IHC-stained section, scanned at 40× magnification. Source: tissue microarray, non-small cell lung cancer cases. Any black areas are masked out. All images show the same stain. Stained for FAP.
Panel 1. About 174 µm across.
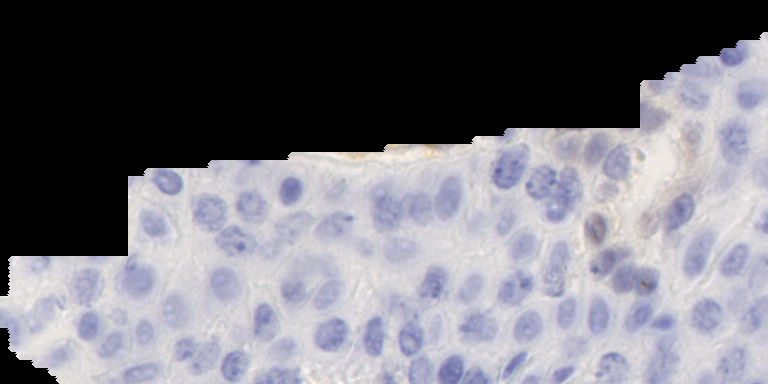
Tumor cells.
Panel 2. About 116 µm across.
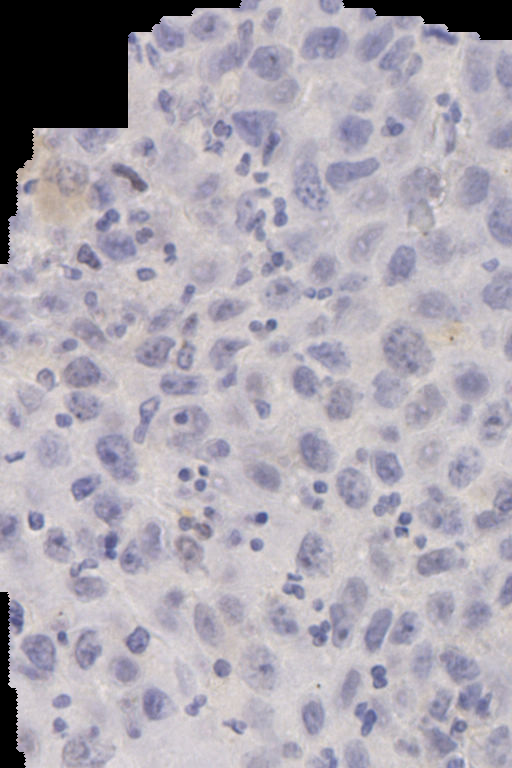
Predominantly tumor cells.
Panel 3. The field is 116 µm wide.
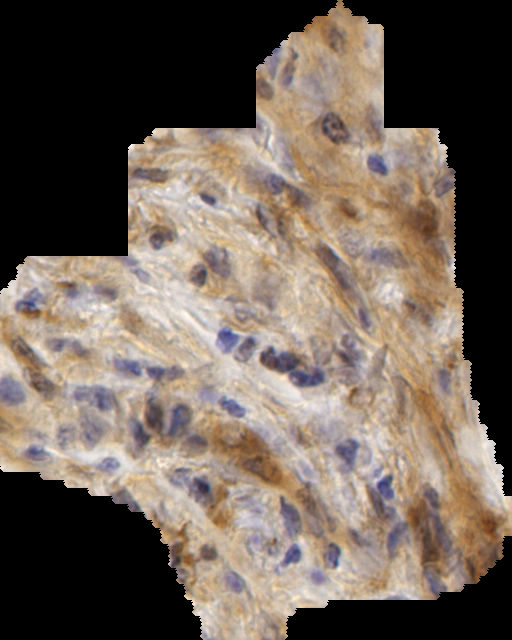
This field shows stroma.
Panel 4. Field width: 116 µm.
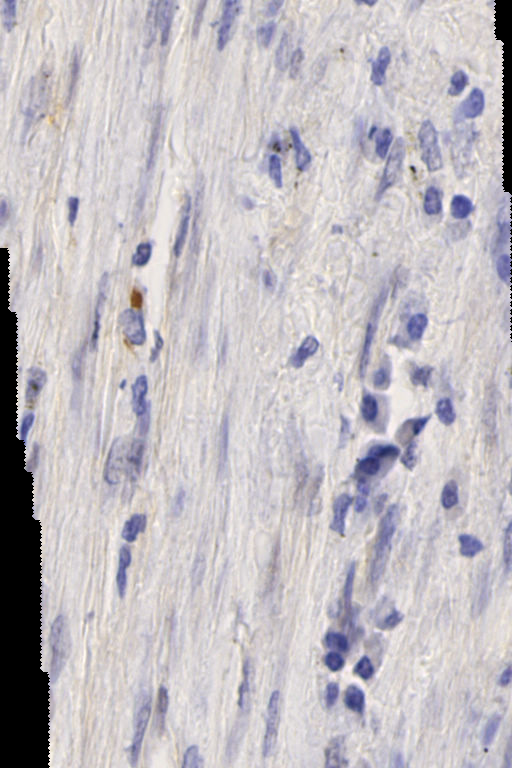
Stroma.
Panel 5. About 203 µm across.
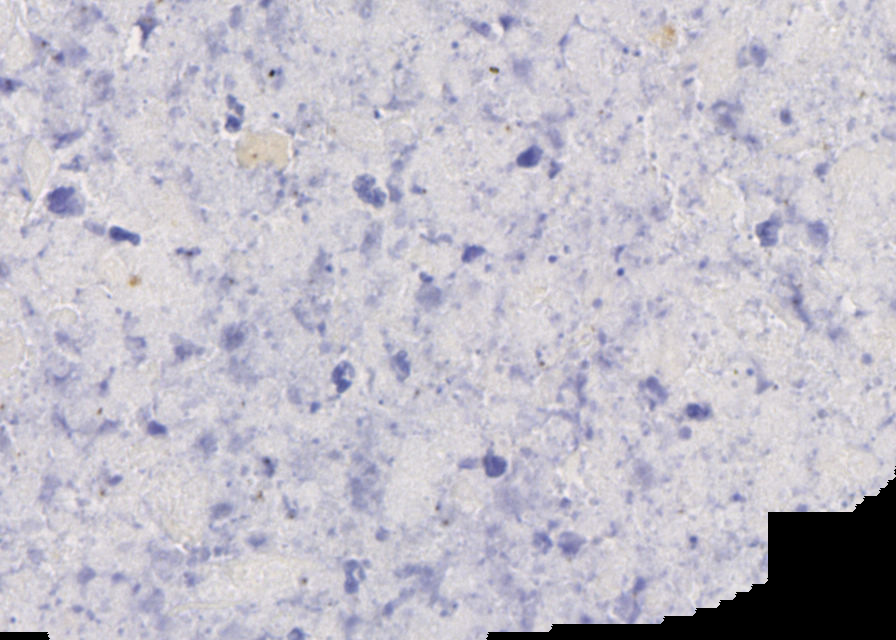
The region was marked as necrosis.
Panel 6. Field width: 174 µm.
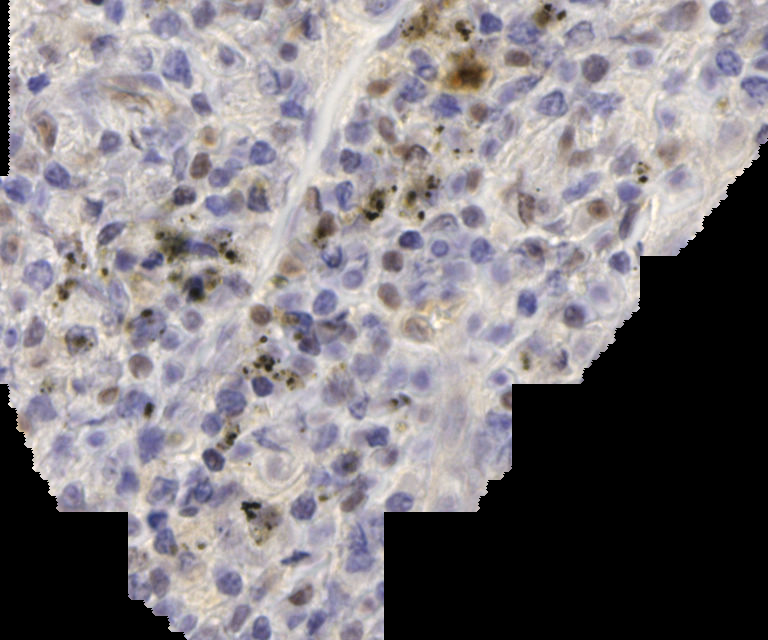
The region was marked as immune cells.